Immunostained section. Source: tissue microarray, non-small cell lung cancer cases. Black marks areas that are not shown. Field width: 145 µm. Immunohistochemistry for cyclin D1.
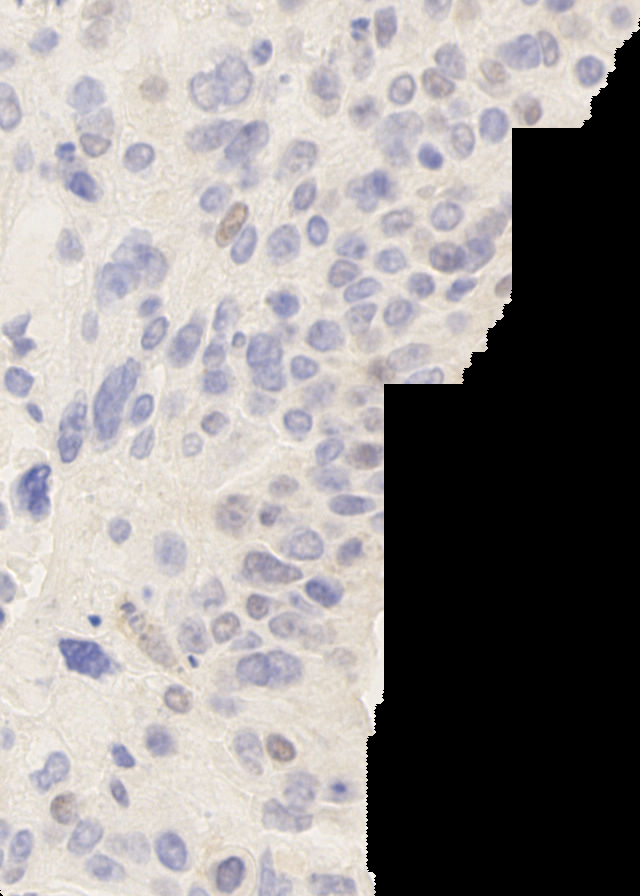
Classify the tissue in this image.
Tumor tissue.